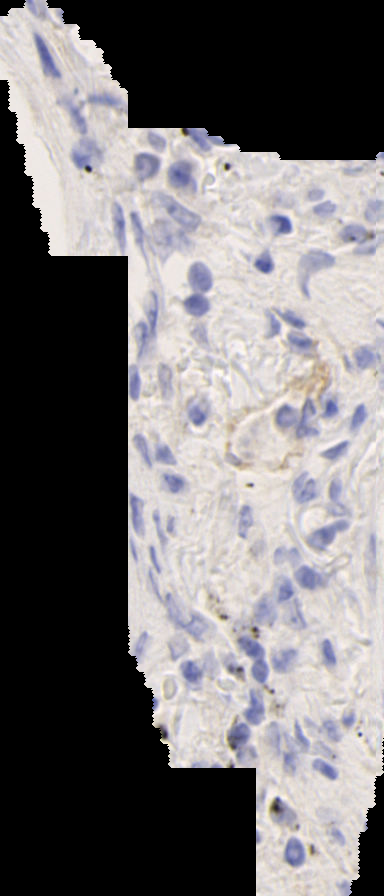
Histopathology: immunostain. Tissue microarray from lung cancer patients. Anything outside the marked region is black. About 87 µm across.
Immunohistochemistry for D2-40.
Stromal tissue.